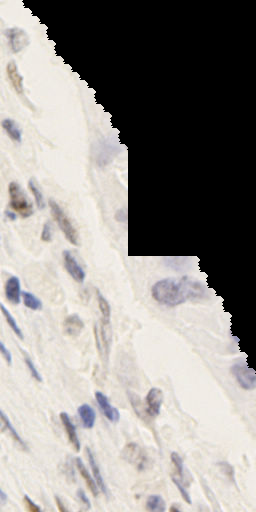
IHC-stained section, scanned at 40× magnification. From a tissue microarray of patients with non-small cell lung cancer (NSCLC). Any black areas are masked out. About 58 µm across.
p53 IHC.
The field consists mainly of stroma.